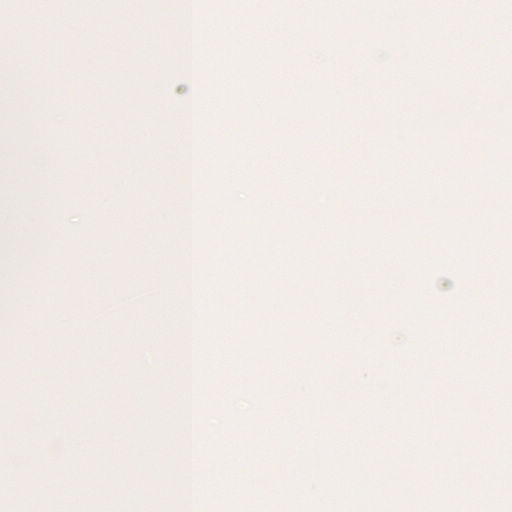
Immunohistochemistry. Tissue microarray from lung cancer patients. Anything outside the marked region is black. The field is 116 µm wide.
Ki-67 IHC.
{"tissue": "background"}